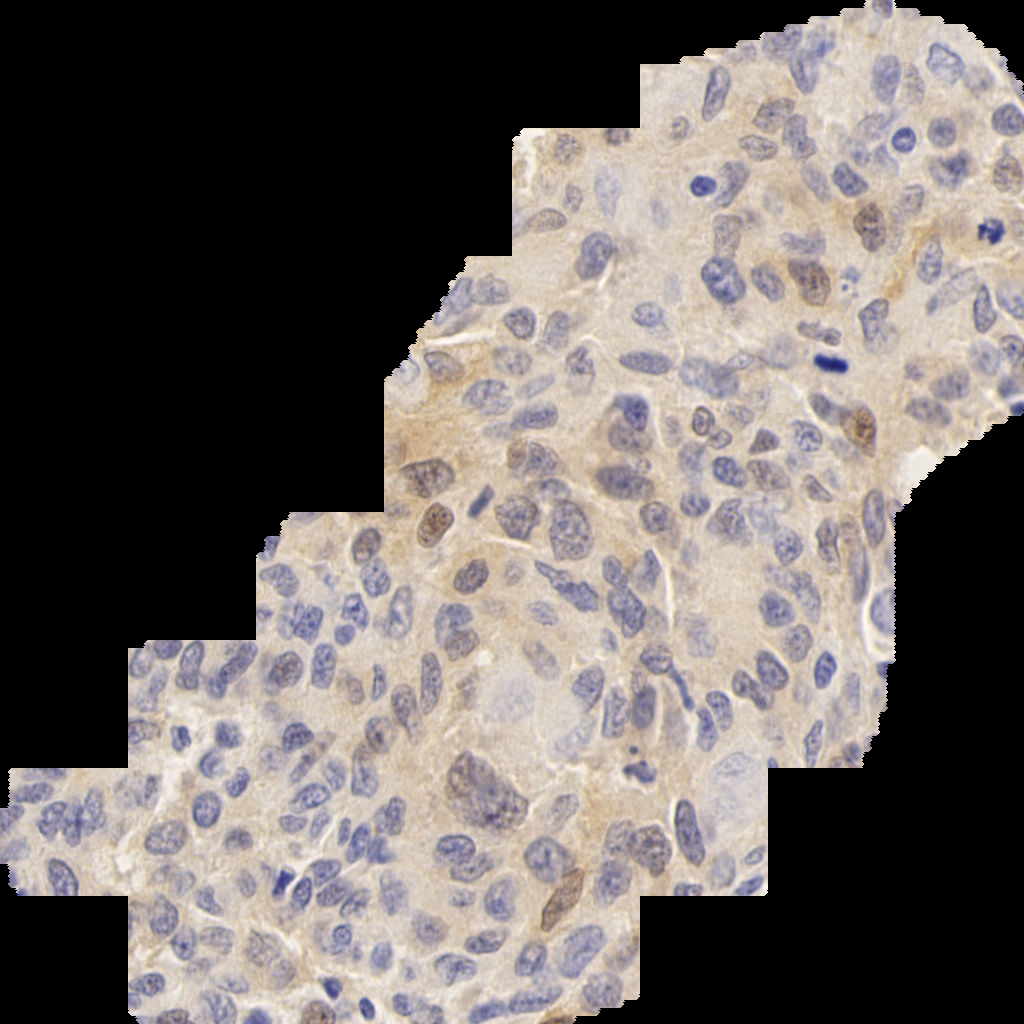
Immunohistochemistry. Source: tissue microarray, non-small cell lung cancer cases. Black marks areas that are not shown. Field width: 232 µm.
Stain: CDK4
Tissue: tumor